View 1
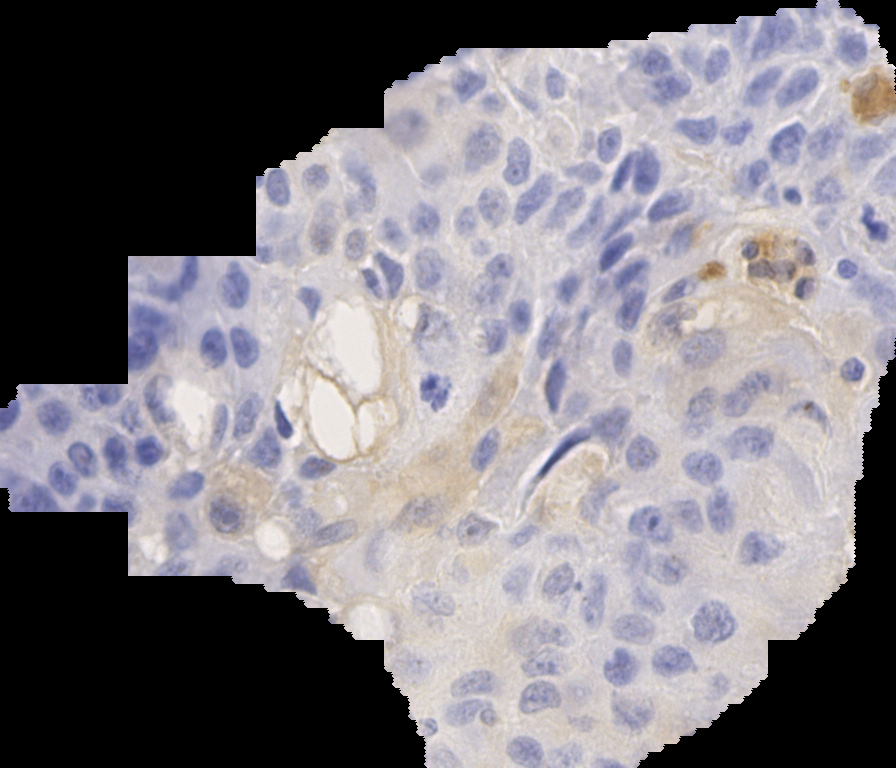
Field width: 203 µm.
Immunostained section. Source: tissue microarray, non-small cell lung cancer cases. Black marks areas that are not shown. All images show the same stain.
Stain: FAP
Tissue: tumor
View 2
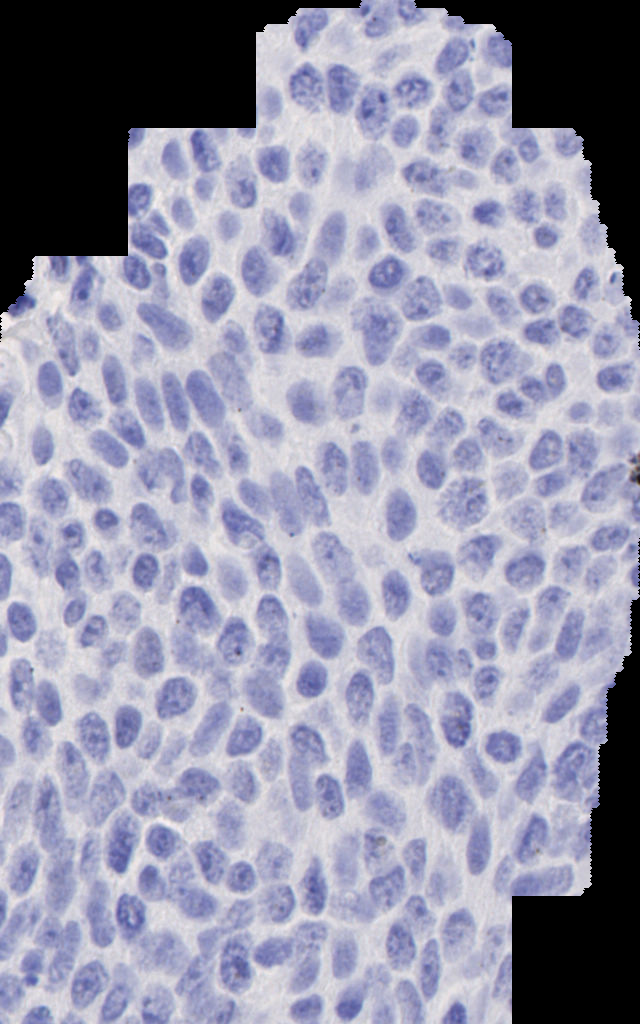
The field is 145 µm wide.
Tissue: tumor
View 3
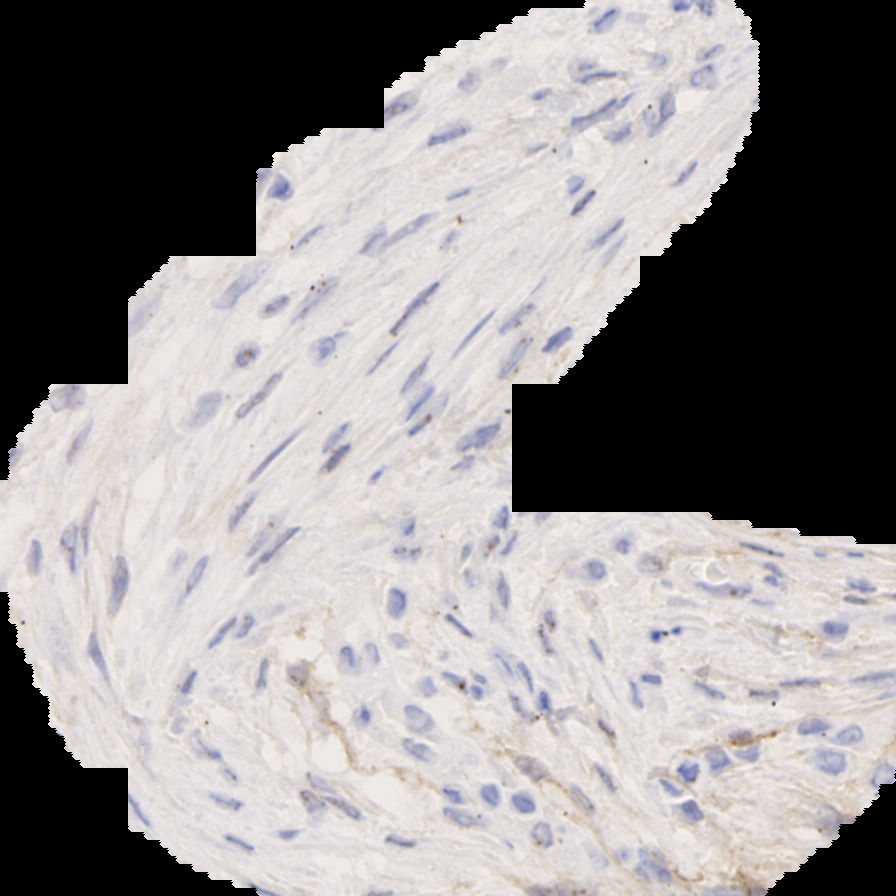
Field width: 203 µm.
Tissue: stroma
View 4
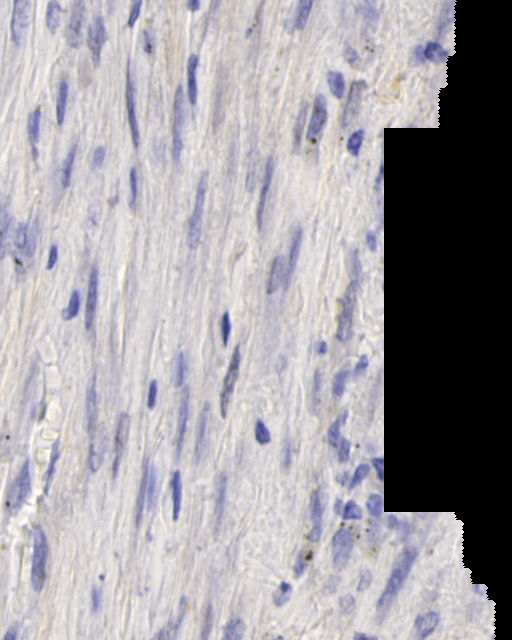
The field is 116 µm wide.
Tissue: stroma